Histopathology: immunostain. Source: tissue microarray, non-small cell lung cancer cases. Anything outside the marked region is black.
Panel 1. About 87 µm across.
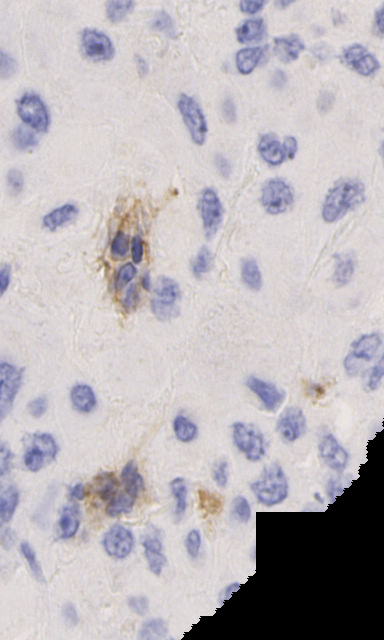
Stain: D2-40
Tissue: tumor
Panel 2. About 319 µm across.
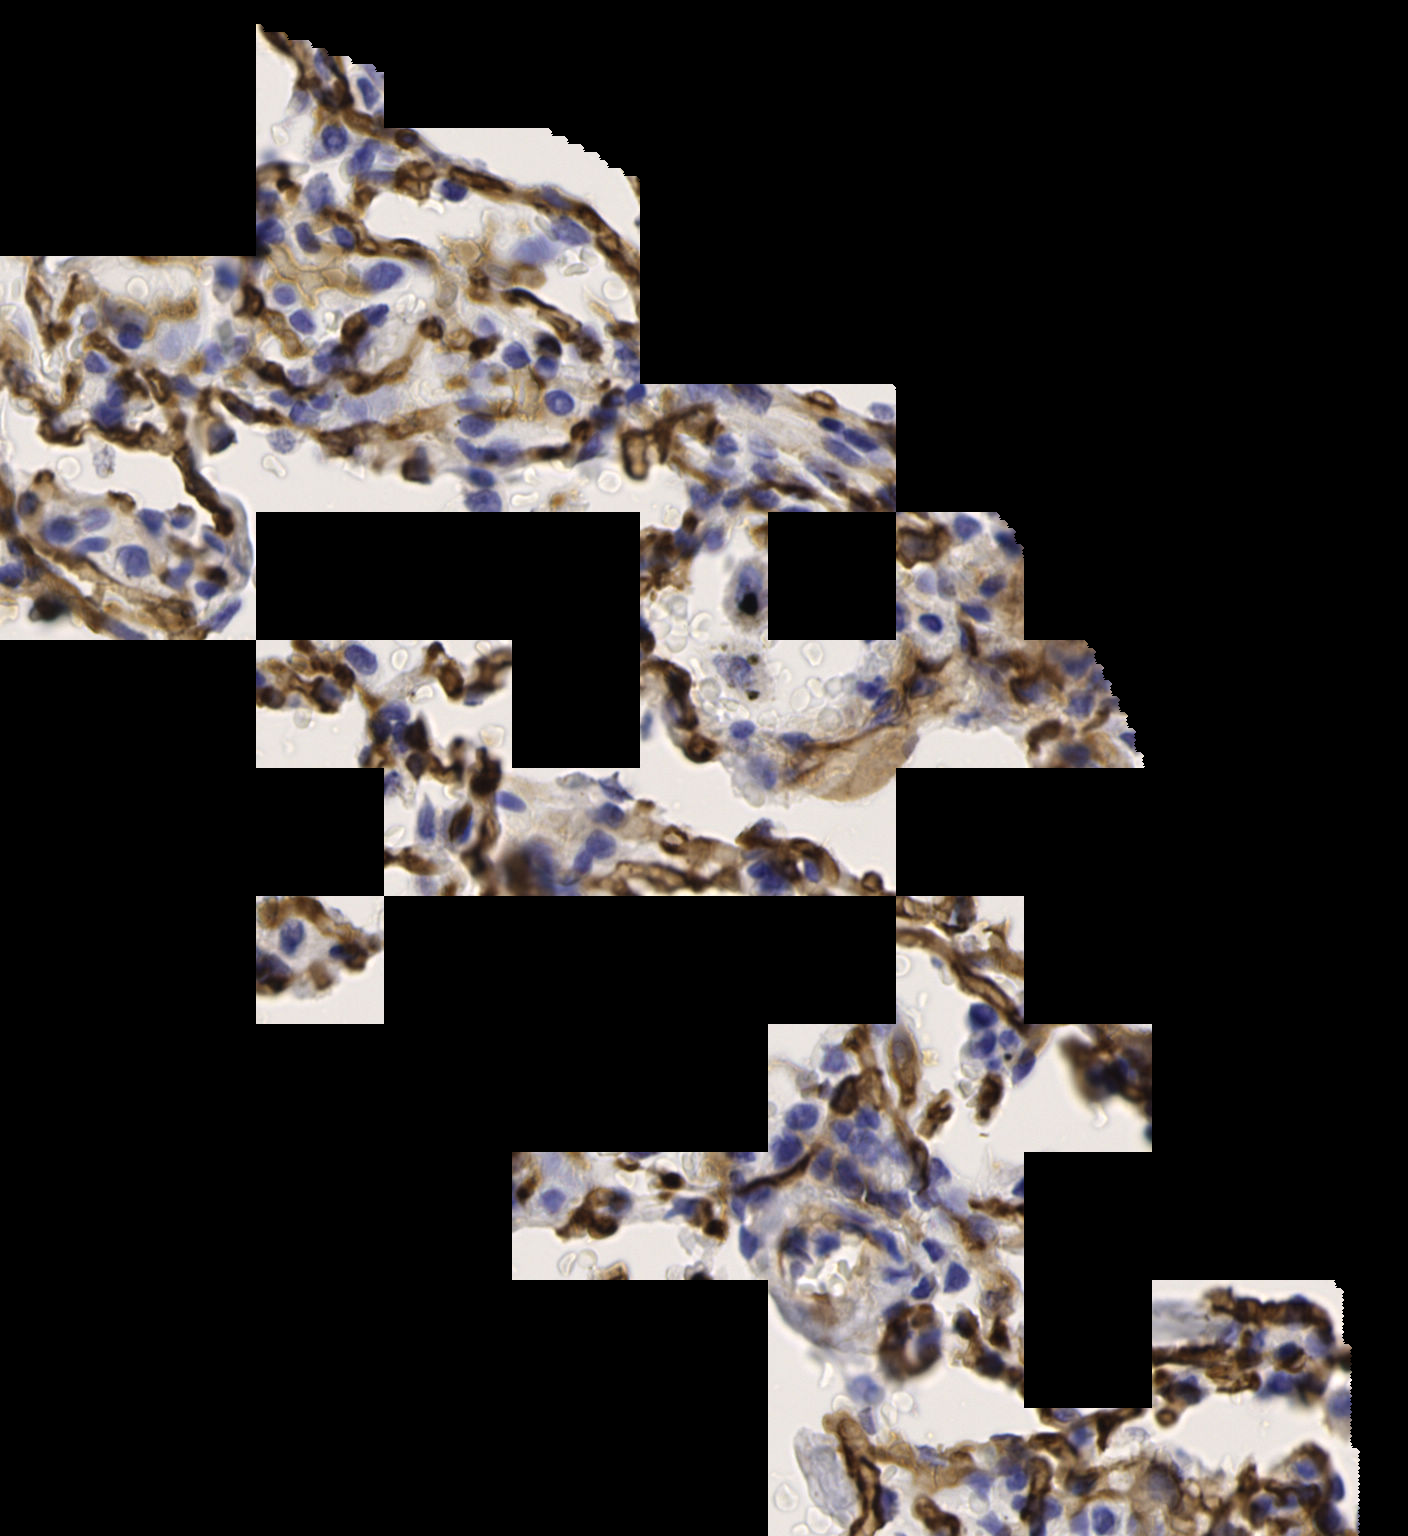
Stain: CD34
Tissue: alveoli
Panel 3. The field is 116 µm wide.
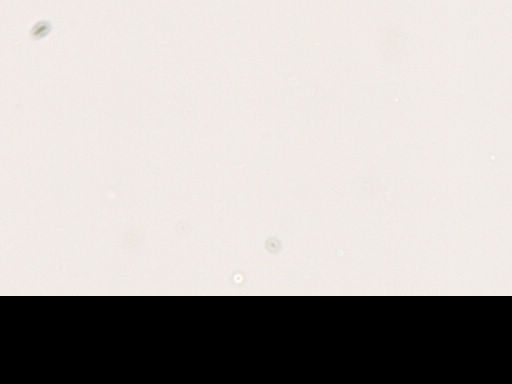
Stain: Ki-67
Tissue: background